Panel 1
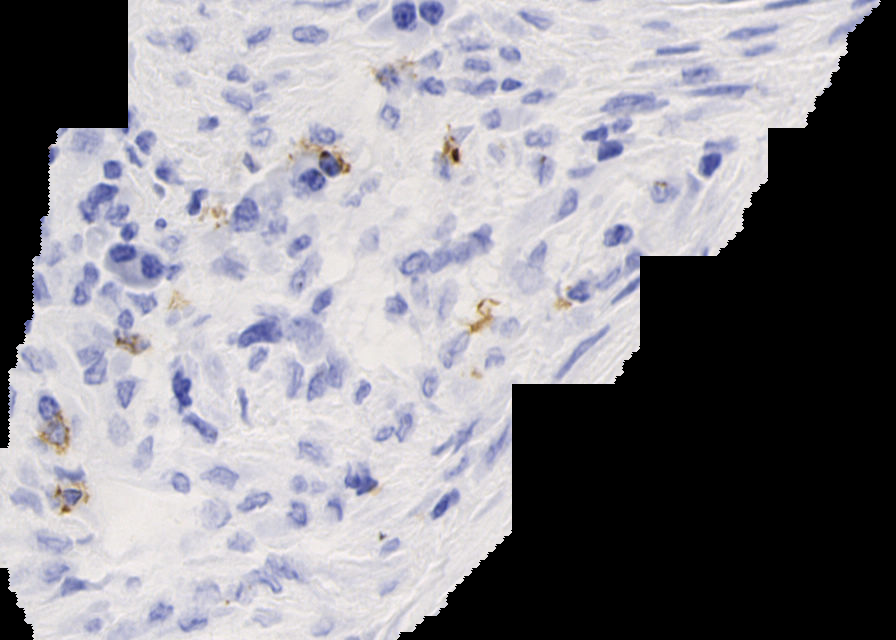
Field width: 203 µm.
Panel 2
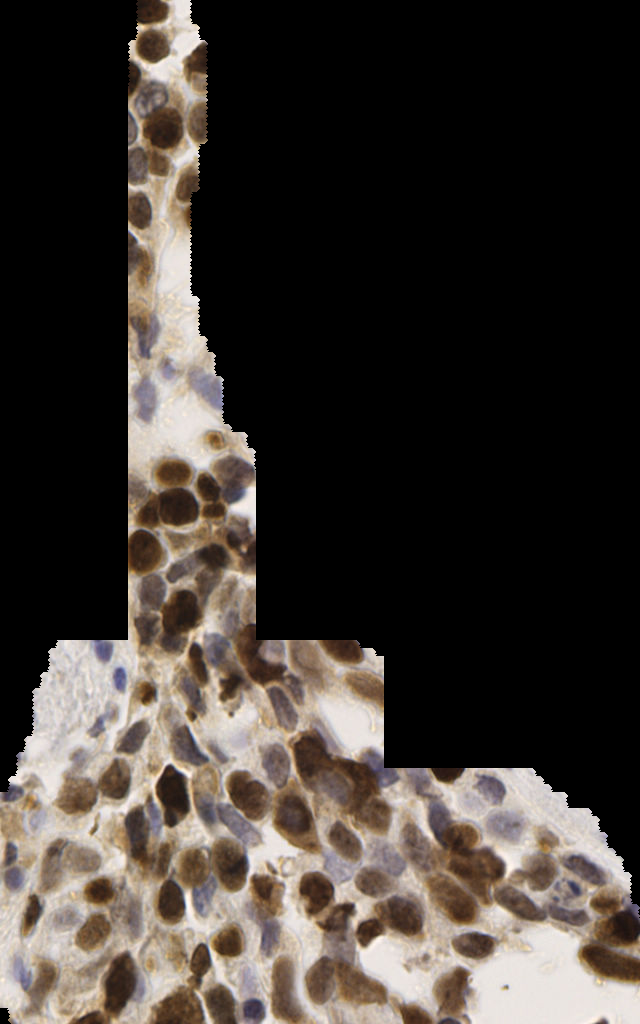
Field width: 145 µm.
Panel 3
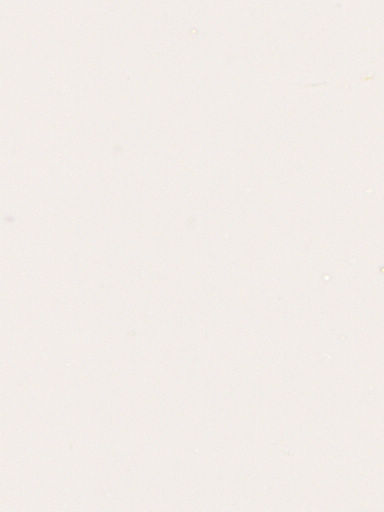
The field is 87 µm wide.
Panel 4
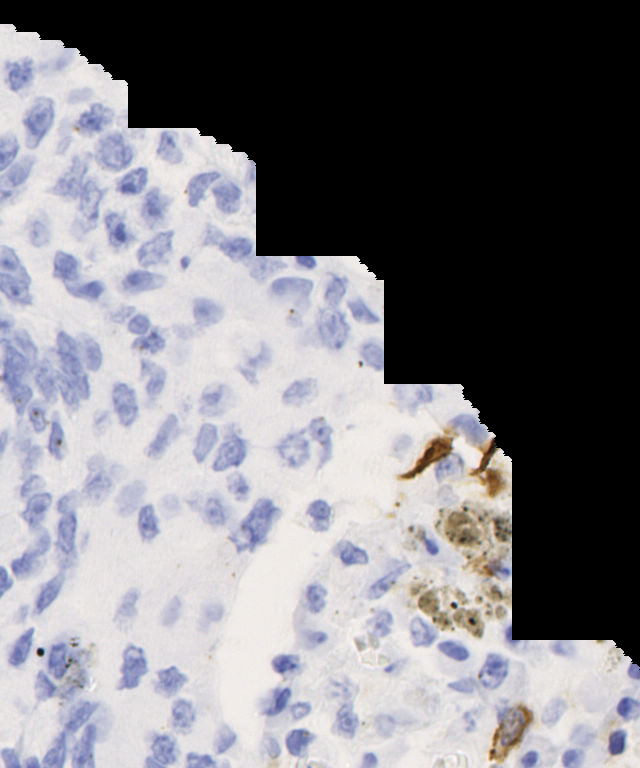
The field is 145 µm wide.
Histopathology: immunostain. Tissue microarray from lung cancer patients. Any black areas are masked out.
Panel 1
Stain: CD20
Tissue: stroma
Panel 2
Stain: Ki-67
Tissue: tumor
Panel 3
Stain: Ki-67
Tissue: background
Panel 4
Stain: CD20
Tissue: tumor